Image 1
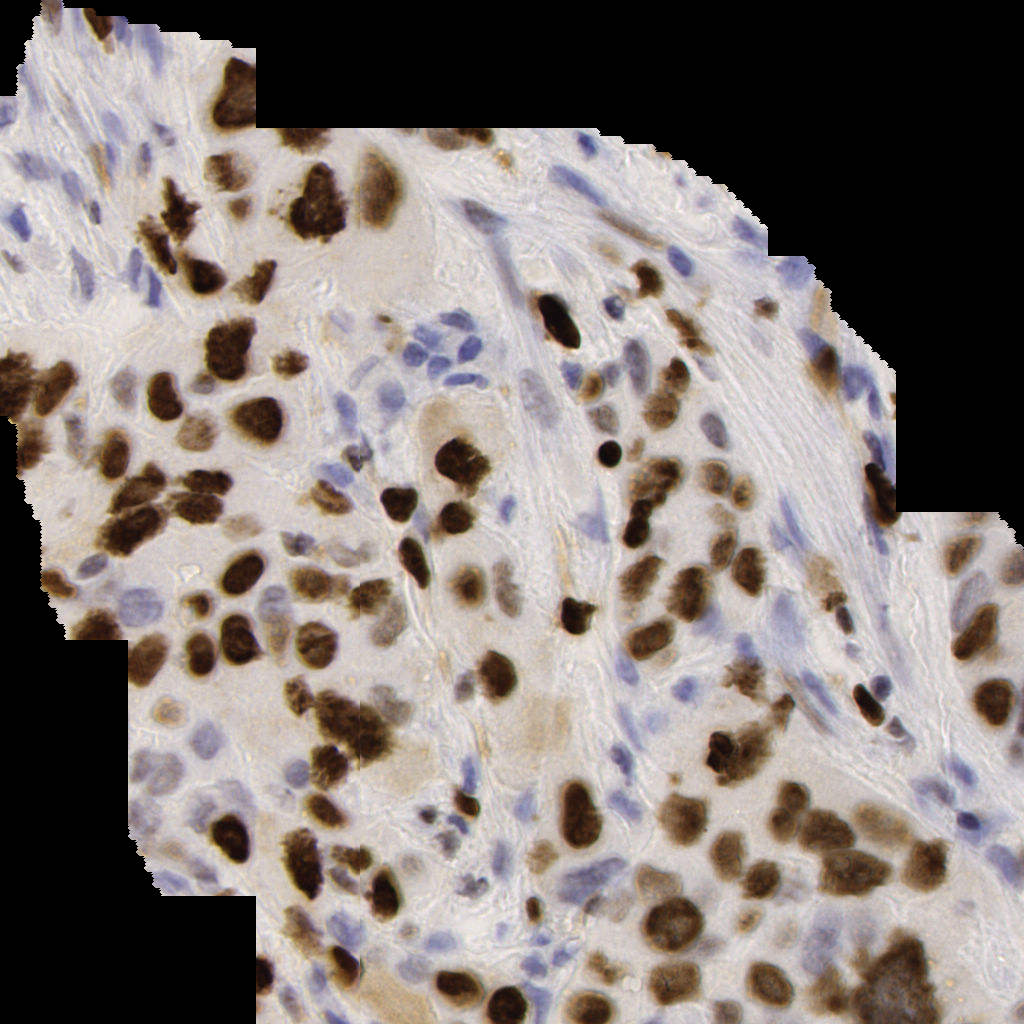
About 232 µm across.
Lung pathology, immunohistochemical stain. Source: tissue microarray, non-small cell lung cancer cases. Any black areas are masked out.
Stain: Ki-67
Tissue: tumor
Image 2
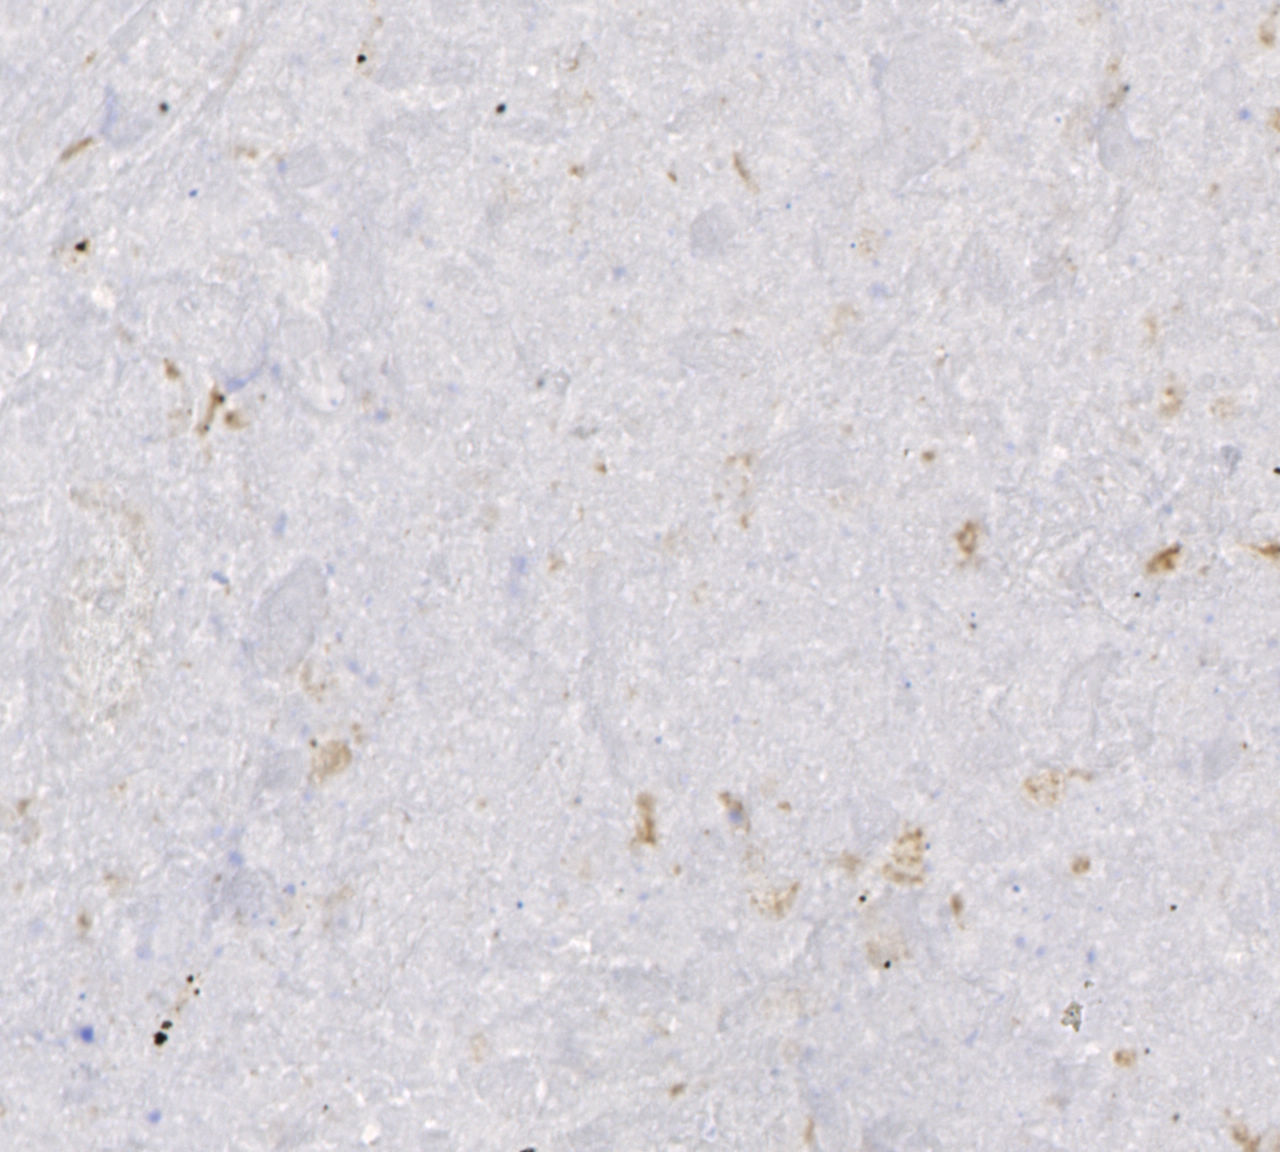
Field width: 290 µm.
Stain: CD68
Tissue: necrosis